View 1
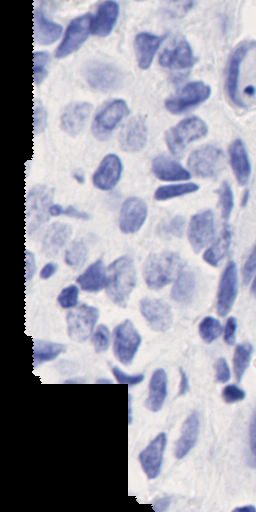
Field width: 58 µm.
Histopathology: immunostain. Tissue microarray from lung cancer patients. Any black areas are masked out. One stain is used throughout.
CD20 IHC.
{"tissue": "tumor"}
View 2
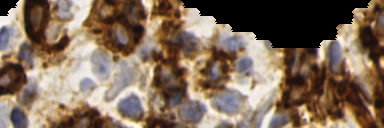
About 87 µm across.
{"tissue": "immune cells"}
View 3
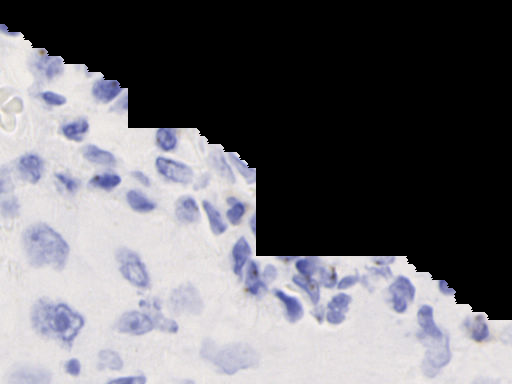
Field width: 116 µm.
{"tissue": "tumor"}